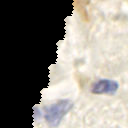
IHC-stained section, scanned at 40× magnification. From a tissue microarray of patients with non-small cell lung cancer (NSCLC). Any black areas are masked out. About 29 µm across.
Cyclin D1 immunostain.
The region was marked as alveolar tissue.